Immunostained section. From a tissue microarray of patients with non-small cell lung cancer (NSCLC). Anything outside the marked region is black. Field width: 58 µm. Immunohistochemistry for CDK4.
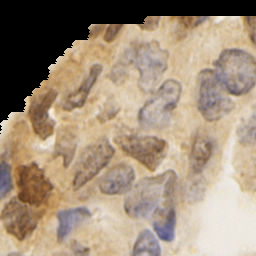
{"tissue": "tumor"}